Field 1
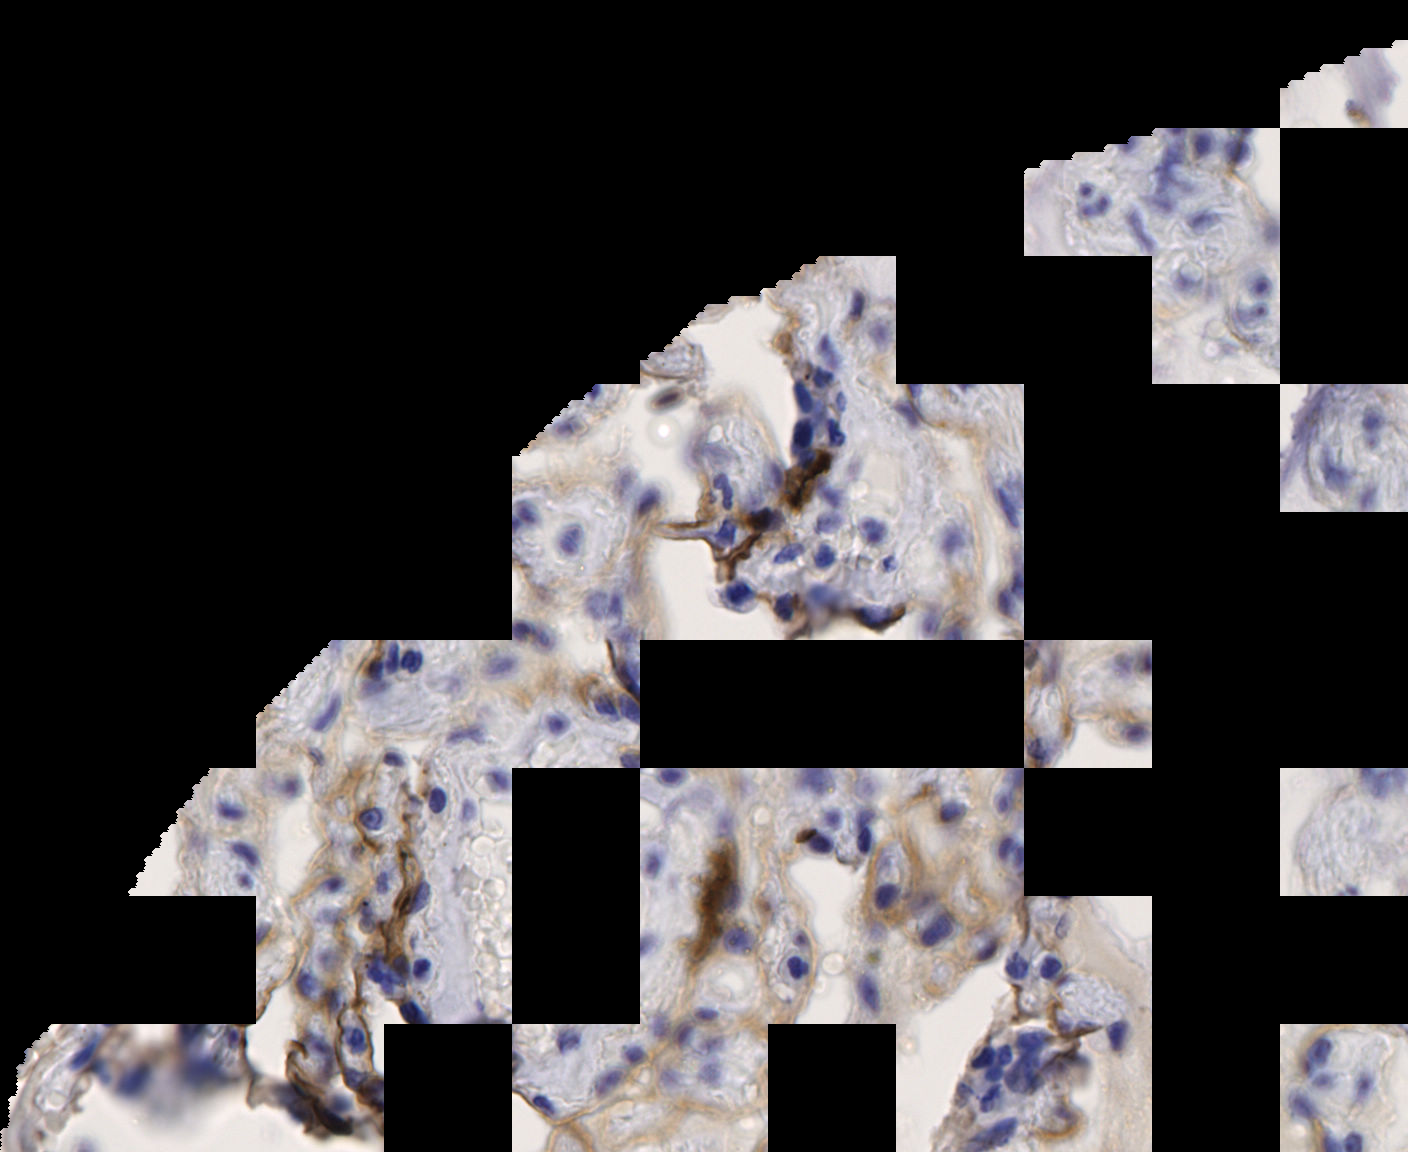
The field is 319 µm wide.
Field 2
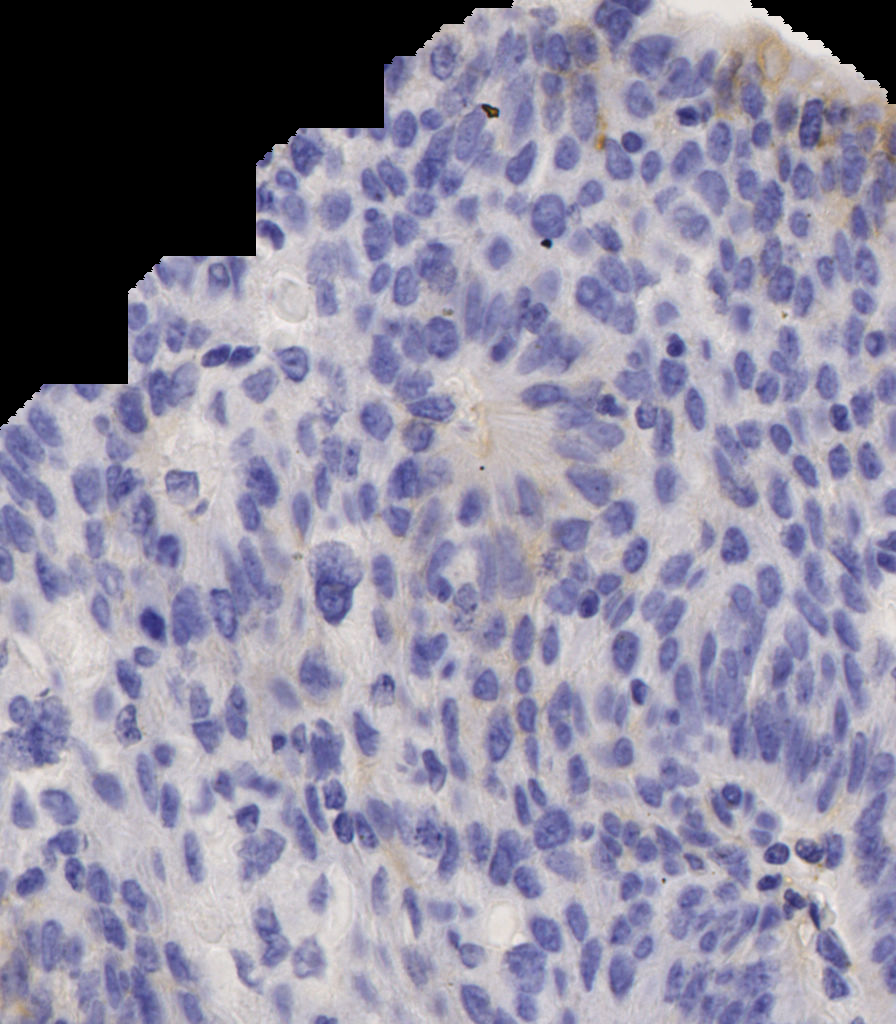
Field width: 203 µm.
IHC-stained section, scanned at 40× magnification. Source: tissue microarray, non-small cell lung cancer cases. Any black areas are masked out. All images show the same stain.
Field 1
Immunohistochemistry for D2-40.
The region was marked as alveoli.
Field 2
Predominantly tumor tissue.